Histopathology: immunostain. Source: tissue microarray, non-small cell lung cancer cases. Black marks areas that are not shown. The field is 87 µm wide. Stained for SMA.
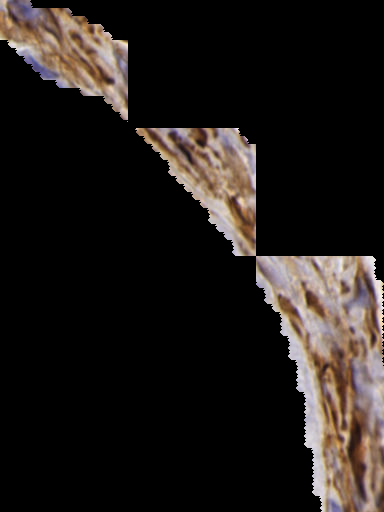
The region was marked as stromal tissue.